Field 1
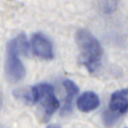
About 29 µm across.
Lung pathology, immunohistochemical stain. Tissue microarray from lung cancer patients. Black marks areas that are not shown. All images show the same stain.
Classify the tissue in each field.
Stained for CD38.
Alveoli.
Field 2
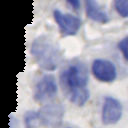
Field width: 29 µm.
Alveoli.
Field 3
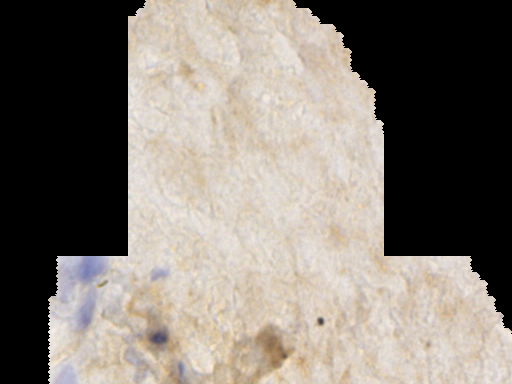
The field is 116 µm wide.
Necrotic tissue.
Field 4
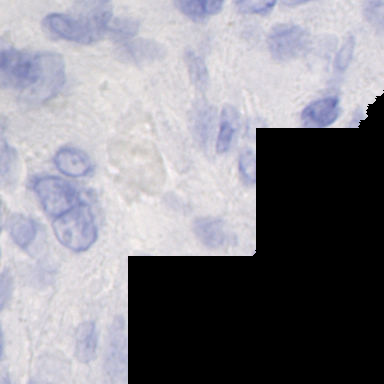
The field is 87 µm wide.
Tumor cells.